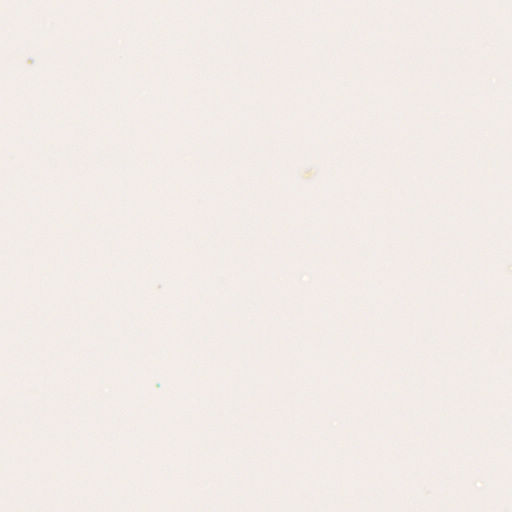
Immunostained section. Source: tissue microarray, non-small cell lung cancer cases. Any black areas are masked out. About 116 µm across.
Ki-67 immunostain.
Tissue type: background.